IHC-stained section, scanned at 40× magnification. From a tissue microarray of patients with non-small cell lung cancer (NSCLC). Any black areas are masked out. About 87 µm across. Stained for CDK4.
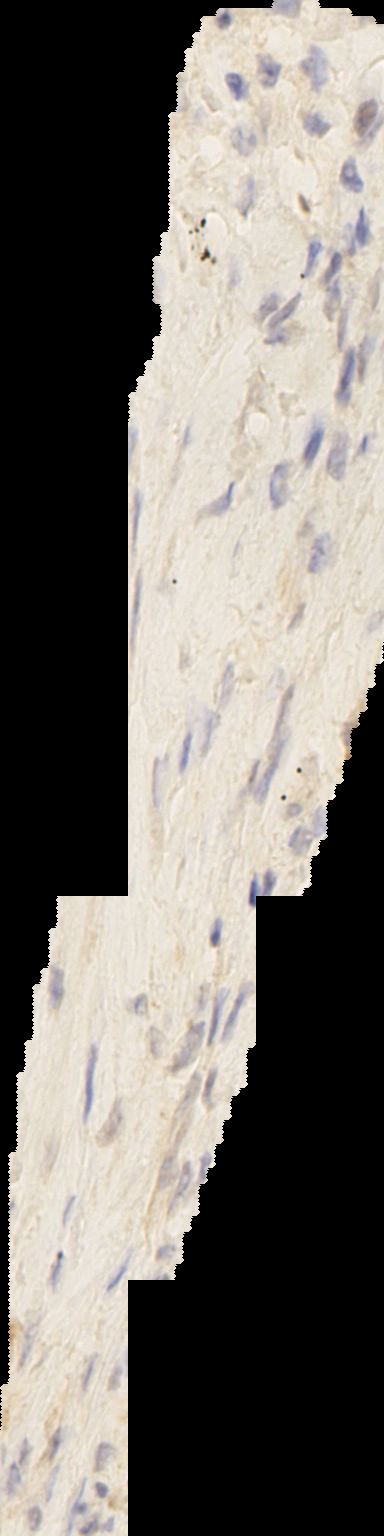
This field shows stromal tissue.